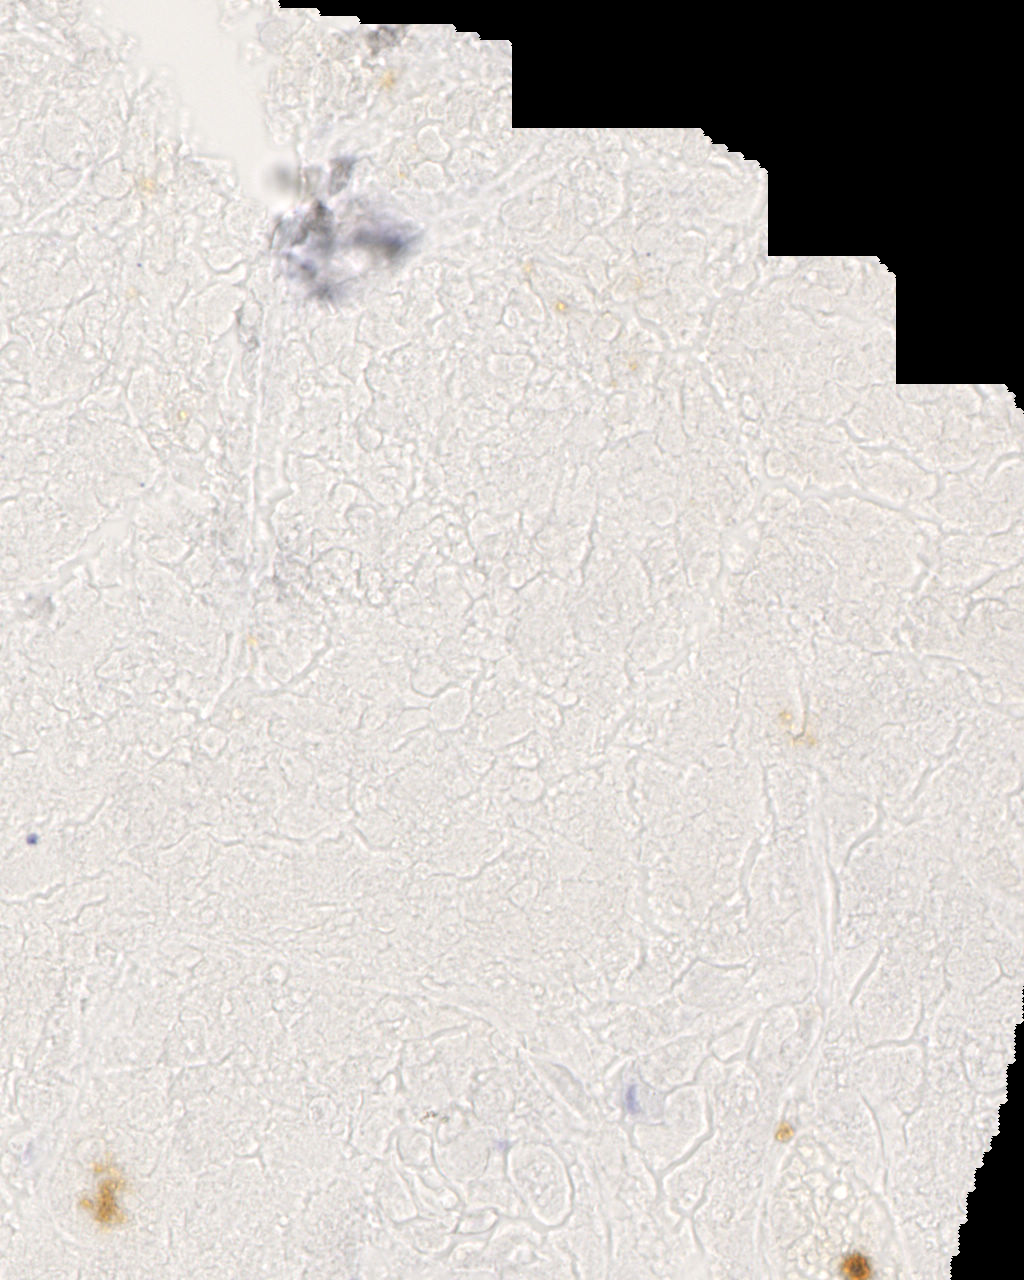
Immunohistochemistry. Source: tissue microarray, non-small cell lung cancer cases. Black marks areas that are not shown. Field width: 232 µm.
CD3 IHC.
The region was marked as necrotic tissue.